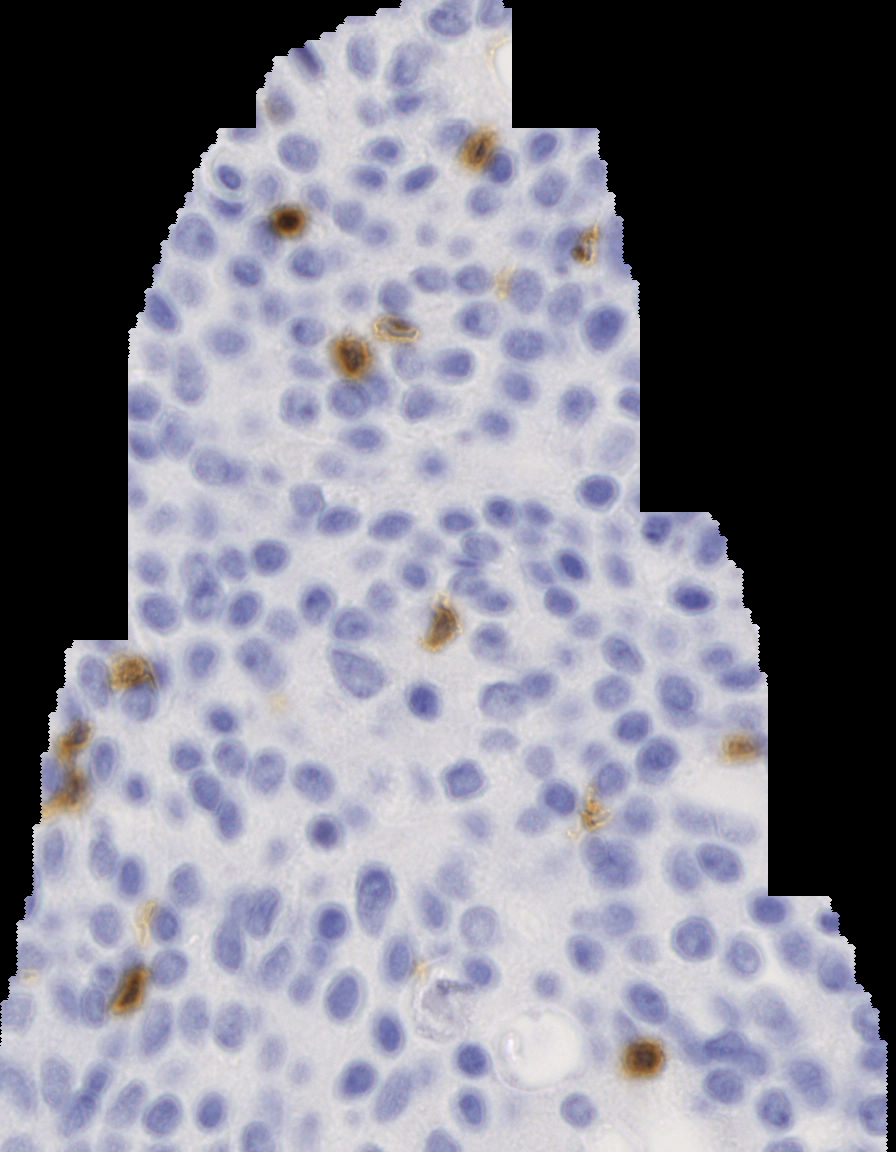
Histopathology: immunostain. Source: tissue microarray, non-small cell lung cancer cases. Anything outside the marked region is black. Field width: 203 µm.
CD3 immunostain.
Tissue type: tumor cells.